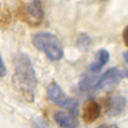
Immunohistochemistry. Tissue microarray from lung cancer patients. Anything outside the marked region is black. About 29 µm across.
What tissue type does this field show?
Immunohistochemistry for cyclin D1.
Alveolar tissue.